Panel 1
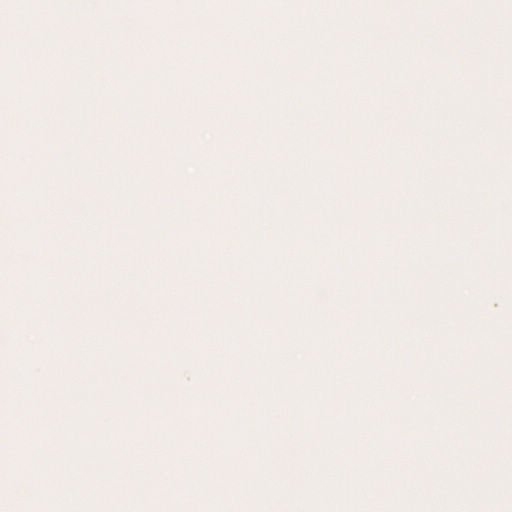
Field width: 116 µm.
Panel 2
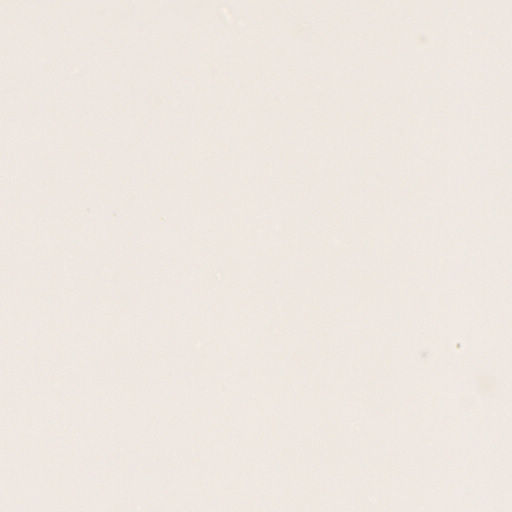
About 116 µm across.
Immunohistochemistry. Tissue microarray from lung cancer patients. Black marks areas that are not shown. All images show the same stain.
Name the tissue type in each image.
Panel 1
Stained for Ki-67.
Background.
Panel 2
Background.